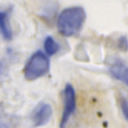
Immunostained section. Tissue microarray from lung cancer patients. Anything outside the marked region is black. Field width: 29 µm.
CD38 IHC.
{"tissue": "alveoli"}